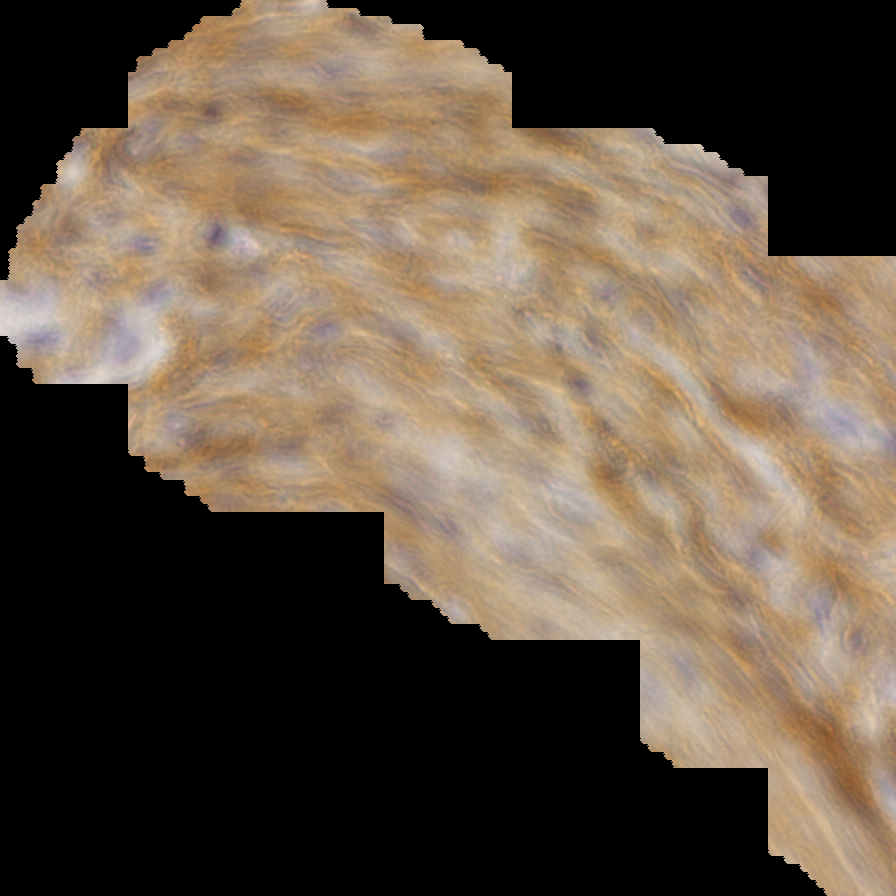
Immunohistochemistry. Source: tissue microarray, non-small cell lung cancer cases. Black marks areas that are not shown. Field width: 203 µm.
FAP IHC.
Tissue type: stroma.